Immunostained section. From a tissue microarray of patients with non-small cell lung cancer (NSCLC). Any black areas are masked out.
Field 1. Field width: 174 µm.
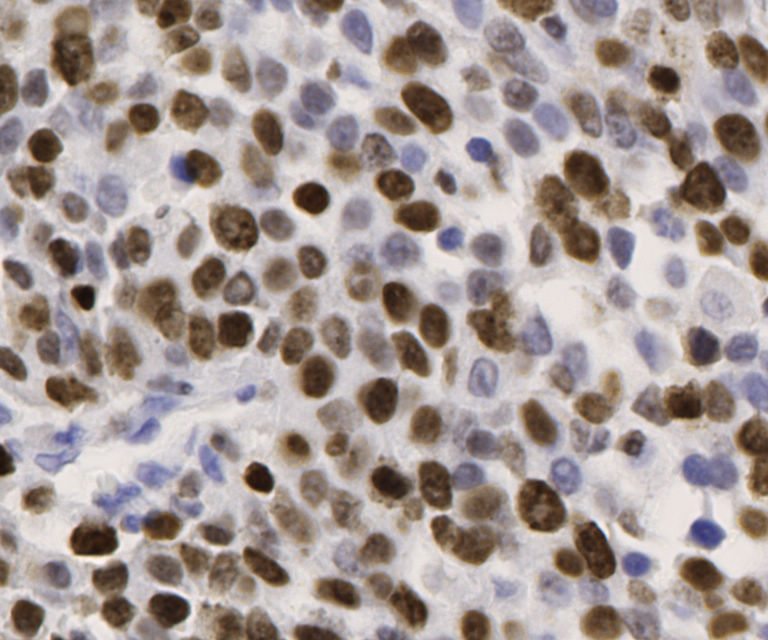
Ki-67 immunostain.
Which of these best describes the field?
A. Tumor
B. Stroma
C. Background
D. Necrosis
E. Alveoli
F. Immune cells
A. Tumor
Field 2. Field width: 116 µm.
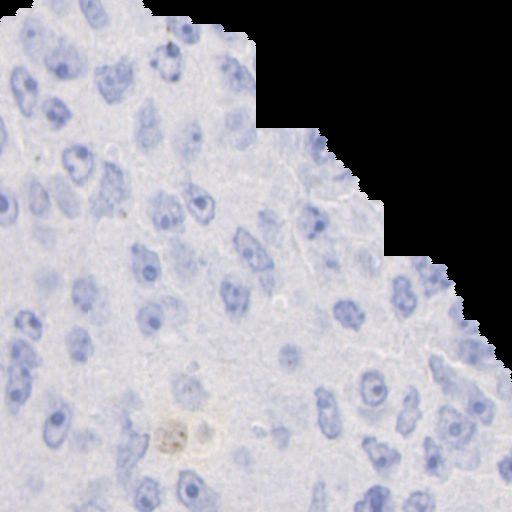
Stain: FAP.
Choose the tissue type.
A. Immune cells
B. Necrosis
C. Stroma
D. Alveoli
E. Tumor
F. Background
E. Tumor